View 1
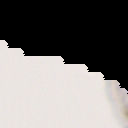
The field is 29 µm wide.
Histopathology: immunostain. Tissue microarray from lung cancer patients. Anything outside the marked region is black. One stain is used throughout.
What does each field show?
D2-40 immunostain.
Alveolar tissue.
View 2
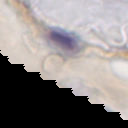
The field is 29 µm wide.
Alveolar tissue.
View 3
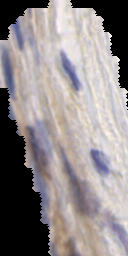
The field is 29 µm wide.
Stroma.
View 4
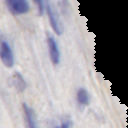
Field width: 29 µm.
Stroma.